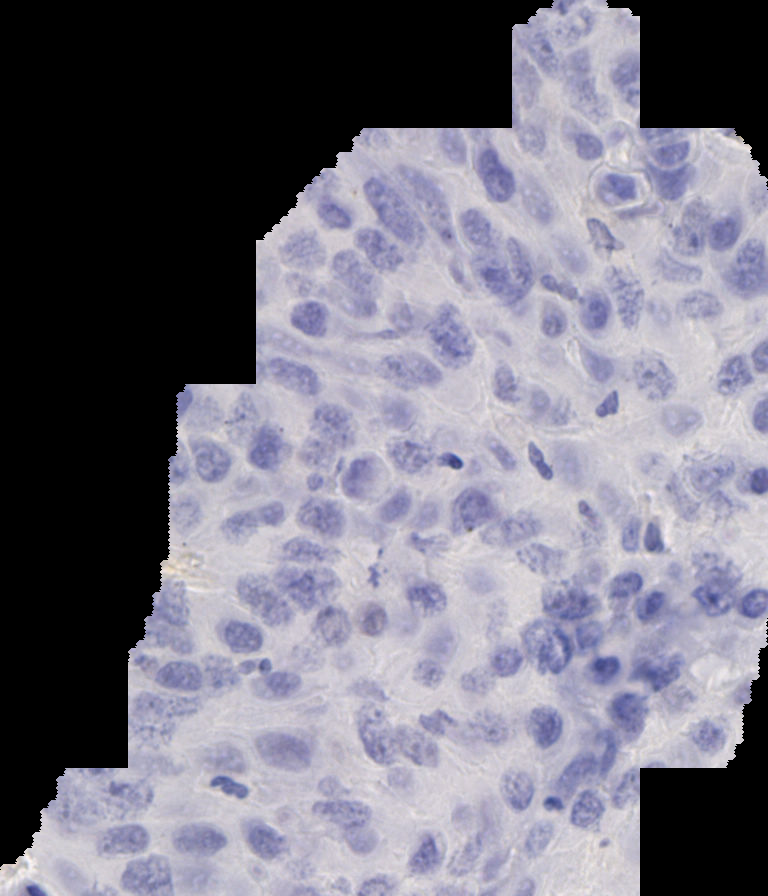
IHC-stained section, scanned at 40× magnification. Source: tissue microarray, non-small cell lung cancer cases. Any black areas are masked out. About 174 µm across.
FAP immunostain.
Tumor tissue.